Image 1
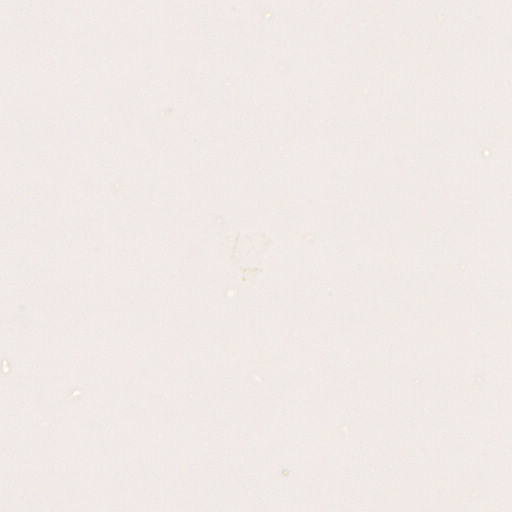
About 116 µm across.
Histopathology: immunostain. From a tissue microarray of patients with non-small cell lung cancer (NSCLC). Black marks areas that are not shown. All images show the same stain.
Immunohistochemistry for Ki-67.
Labeled "background".
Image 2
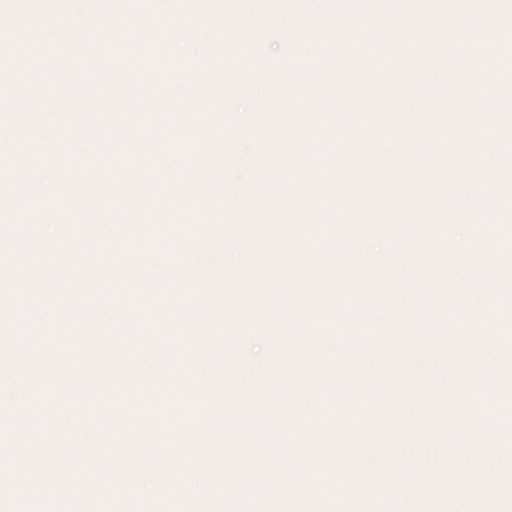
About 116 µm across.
Tissue type: background.
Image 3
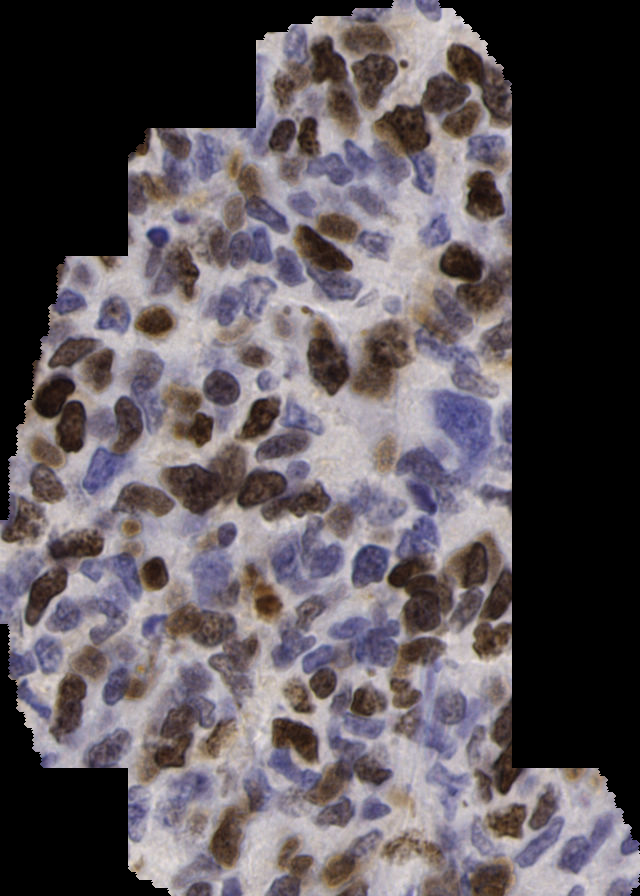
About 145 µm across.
Tumor.